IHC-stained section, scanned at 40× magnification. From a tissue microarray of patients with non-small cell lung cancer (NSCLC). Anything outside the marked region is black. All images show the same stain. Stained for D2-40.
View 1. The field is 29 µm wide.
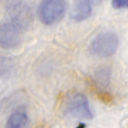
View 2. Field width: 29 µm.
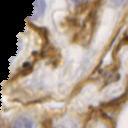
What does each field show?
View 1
Alveoli.
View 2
Alveoli.